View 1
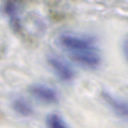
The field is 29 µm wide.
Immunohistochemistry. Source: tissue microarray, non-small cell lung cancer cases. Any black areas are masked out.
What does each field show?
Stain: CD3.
Alveolar tissue.
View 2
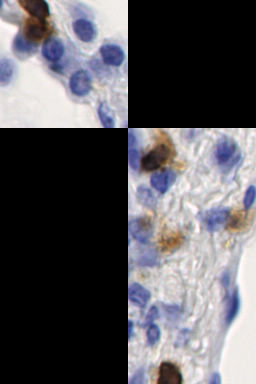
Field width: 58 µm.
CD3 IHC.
Alveolar tissue.